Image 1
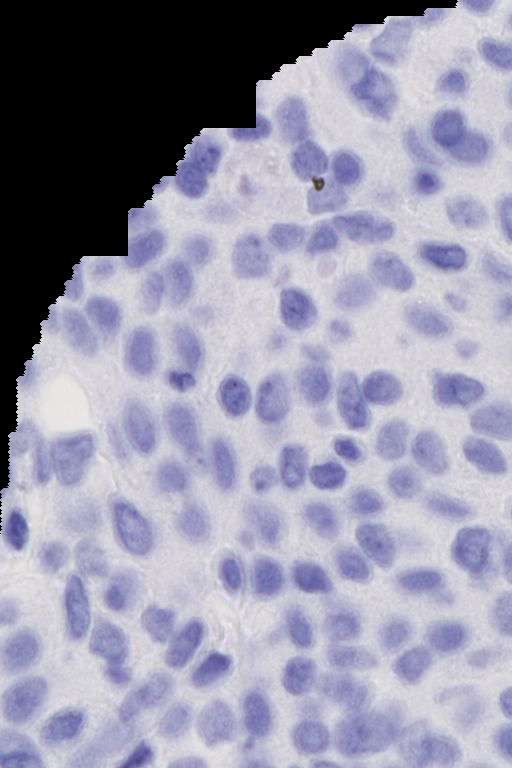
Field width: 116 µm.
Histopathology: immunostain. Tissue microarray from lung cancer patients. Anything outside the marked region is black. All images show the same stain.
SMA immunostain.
Tumor tissue.
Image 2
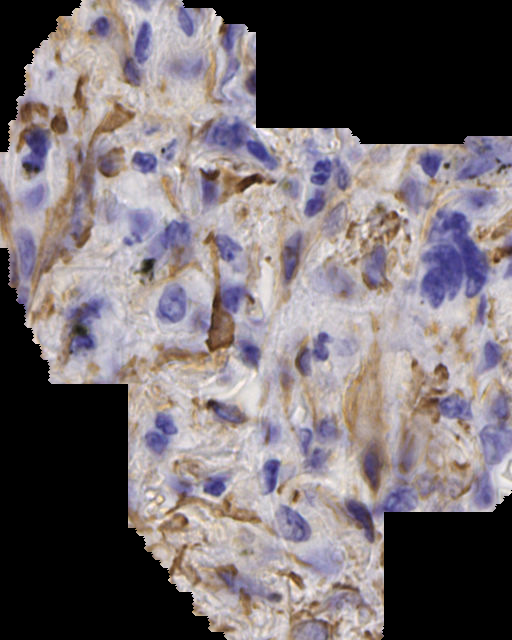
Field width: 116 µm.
Predominantly stromal tissue.
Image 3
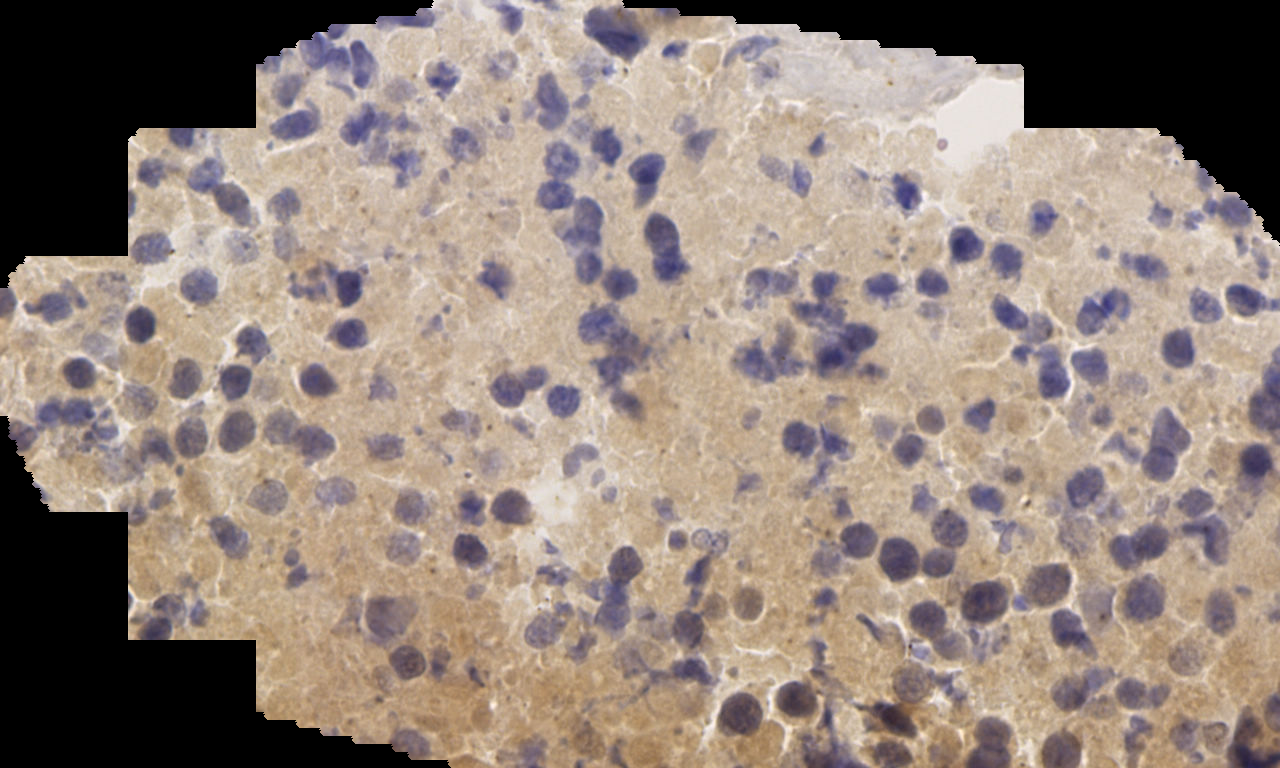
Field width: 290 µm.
Necrotic tissue.